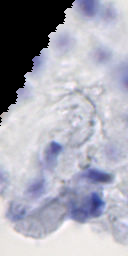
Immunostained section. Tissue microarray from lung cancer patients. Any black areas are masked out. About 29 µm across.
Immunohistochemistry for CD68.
This field shows alveoli.